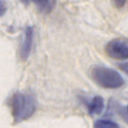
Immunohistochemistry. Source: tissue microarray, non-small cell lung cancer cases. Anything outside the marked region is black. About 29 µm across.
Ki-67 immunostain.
The region was marked as alveoli.